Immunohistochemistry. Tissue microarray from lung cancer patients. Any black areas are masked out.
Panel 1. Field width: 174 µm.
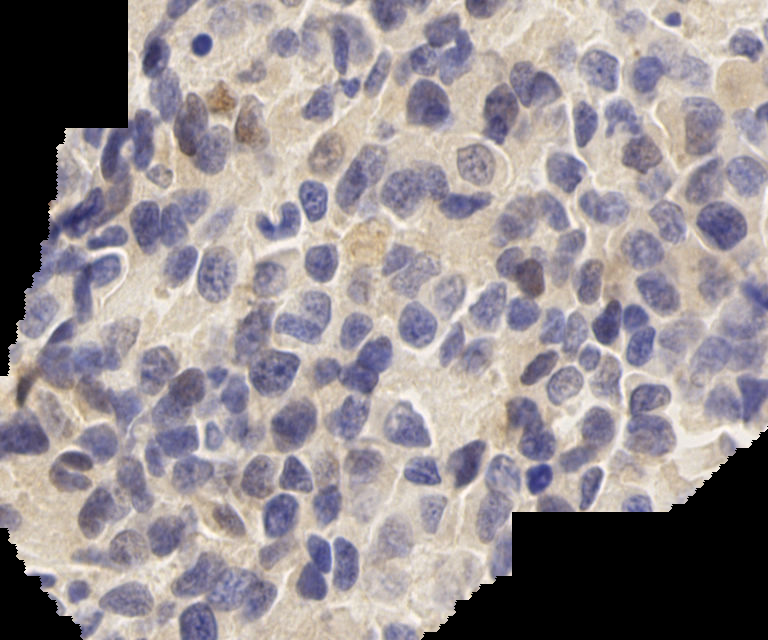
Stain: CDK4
Tissue: tumor
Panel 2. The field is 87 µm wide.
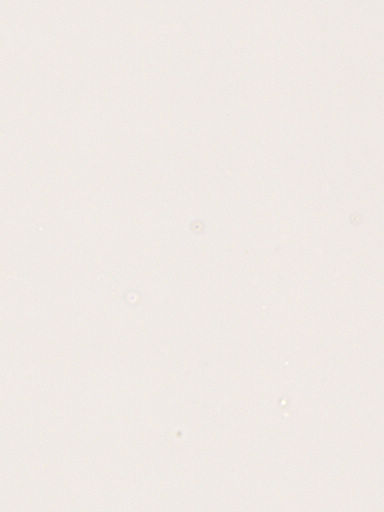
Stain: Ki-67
Tissue: background